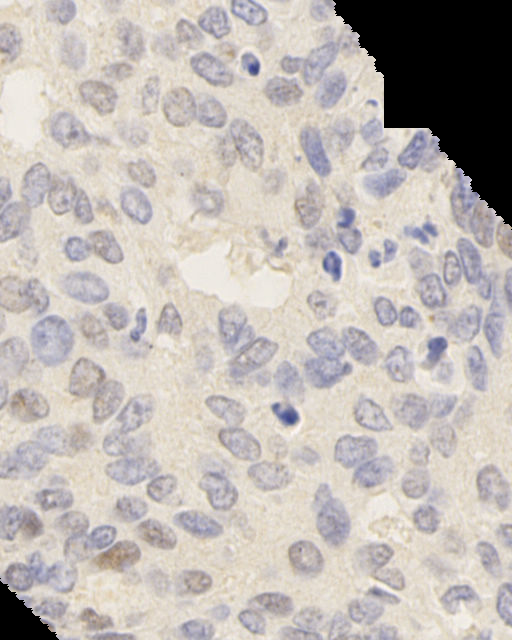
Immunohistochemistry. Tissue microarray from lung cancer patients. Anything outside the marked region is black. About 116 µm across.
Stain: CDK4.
This field shows tumor cells.